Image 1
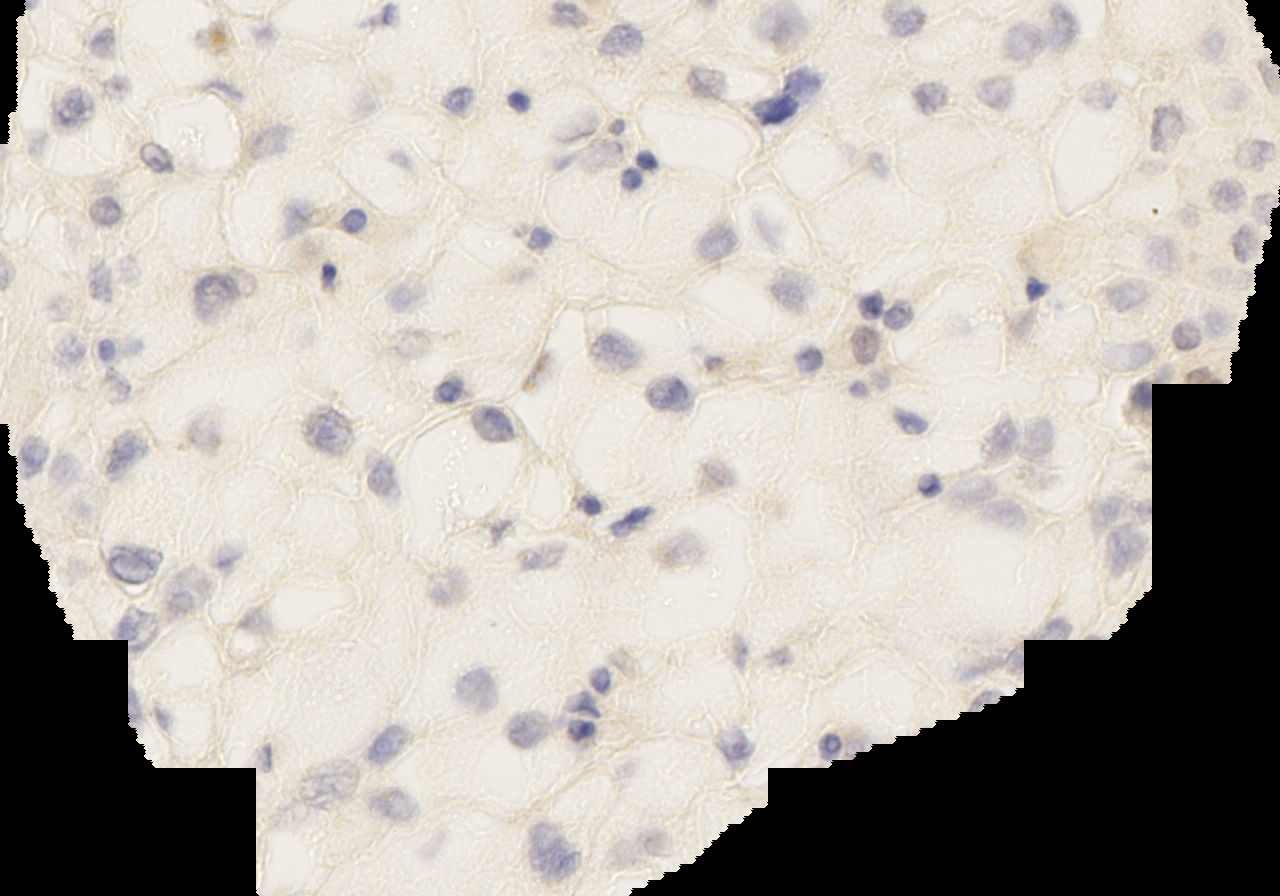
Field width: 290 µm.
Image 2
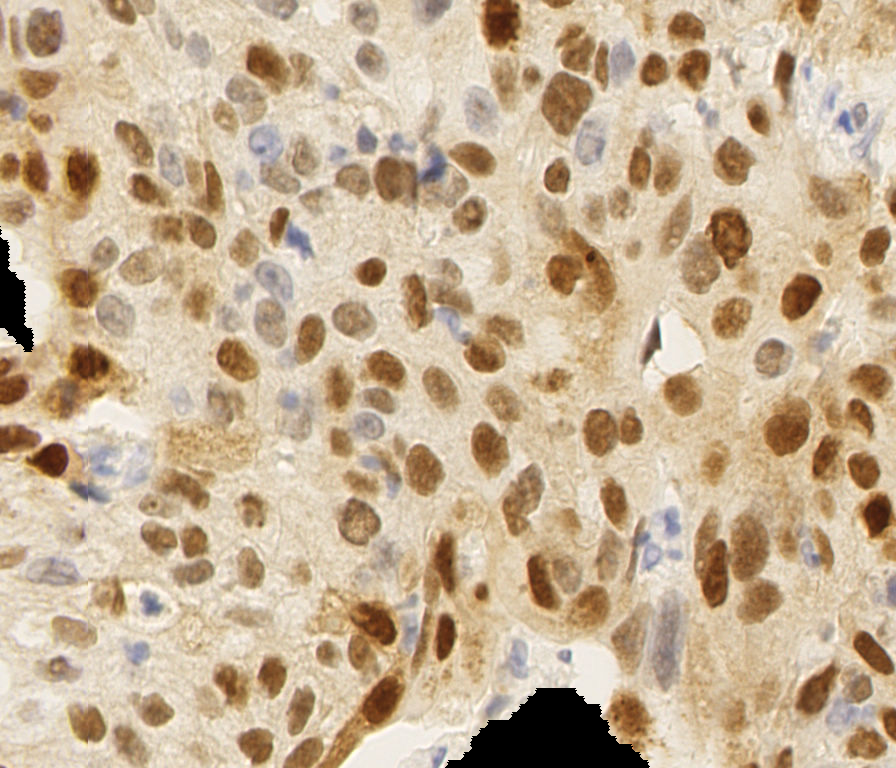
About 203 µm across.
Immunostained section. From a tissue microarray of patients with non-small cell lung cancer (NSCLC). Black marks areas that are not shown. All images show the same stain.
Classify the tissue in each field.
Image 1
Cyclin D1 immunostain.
Tumor.
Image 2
Tumor.